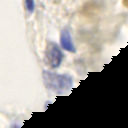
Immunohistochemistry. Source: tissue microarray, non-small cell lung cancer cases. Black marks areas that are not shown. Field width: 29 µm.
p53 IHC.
This field shows alveolar tissue.